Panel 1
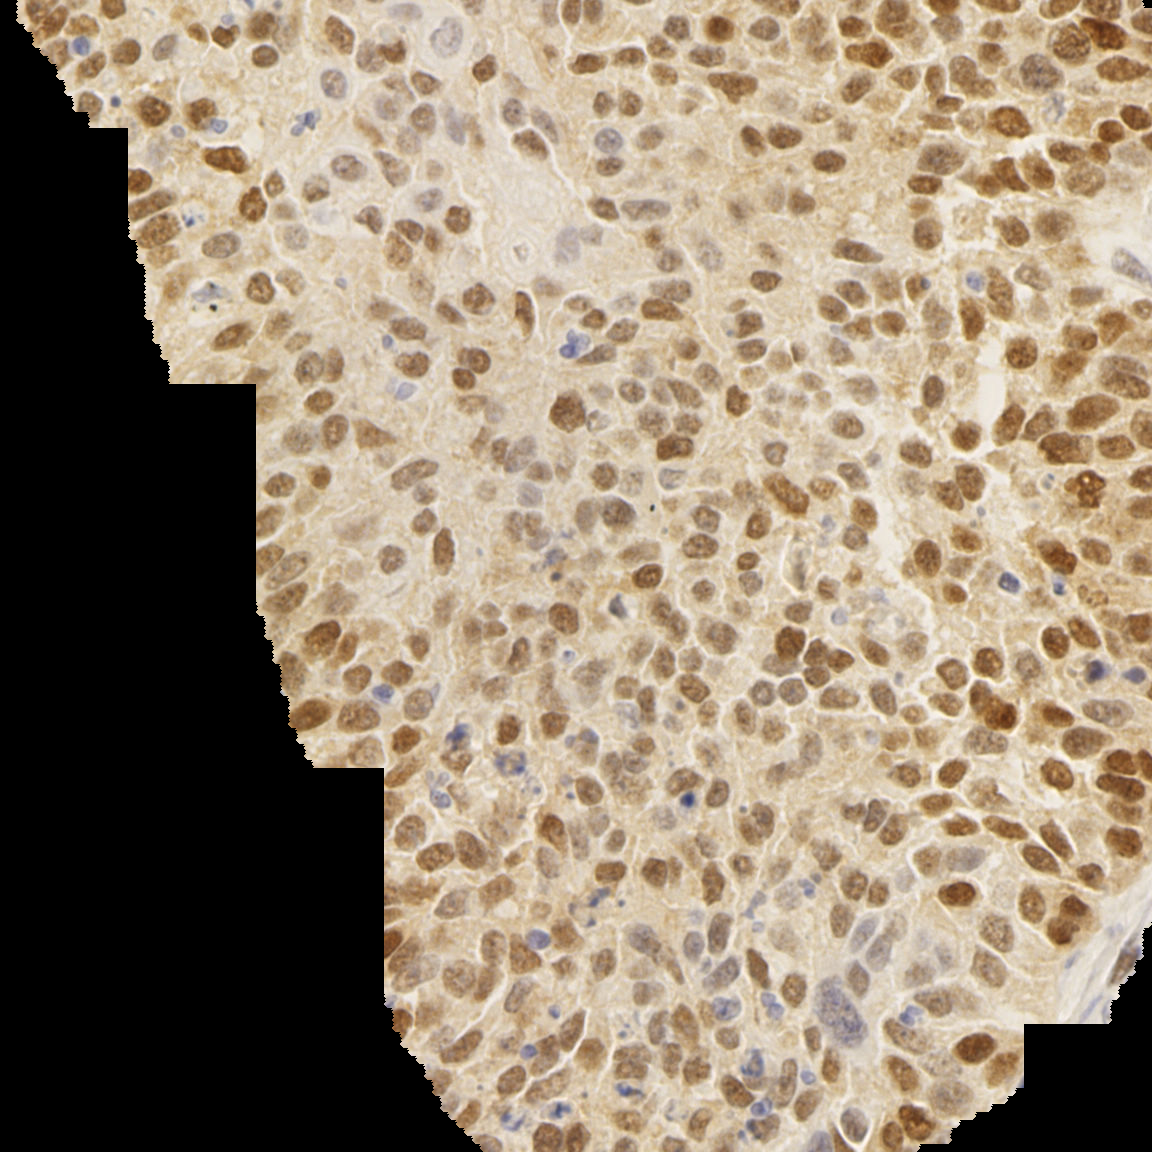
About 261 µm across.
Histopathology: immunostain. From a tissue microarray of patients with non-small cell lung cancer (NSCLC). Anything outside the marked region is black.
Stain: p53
Tissue: tumor
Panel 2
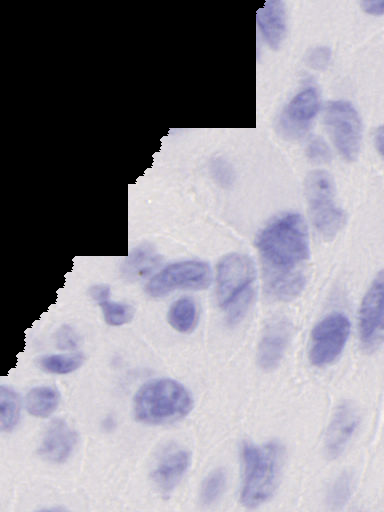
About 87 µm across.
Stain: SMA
Tissue: tumor
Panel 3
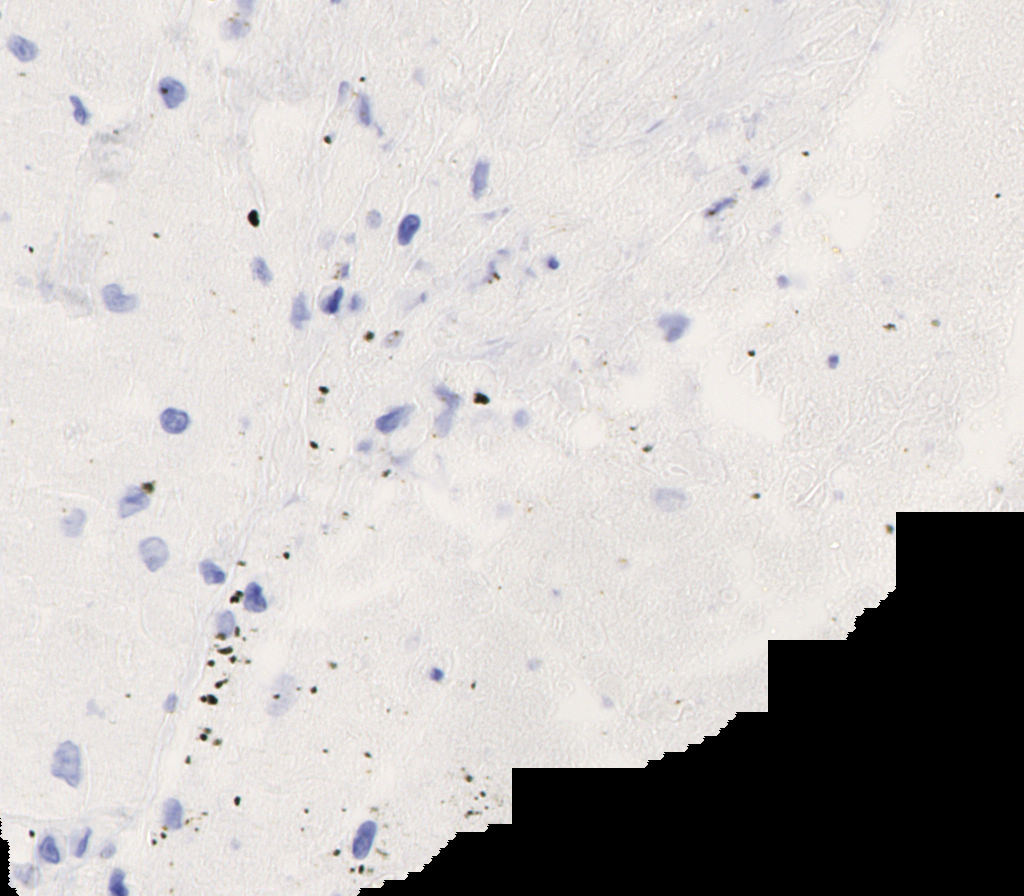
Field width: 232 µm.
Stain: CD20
Tissue: necrosis